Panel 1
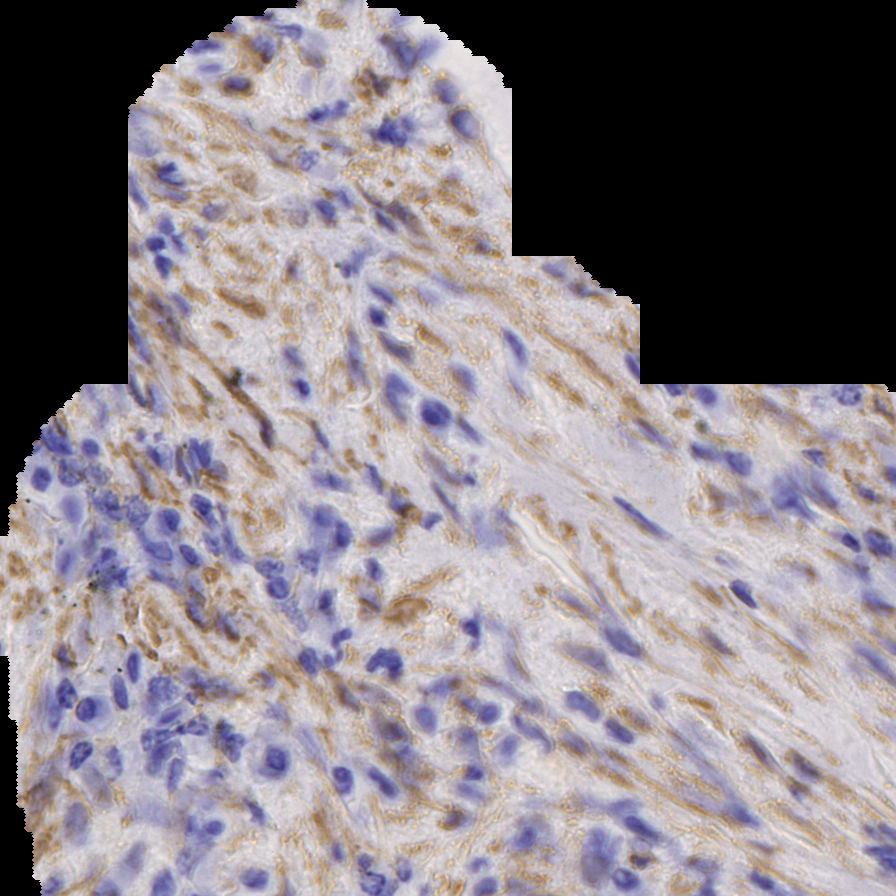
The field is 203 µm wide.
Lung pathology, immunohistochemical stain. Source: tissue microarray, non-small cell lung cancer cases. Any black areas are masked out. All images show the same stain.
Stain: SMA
Tissue: stroma
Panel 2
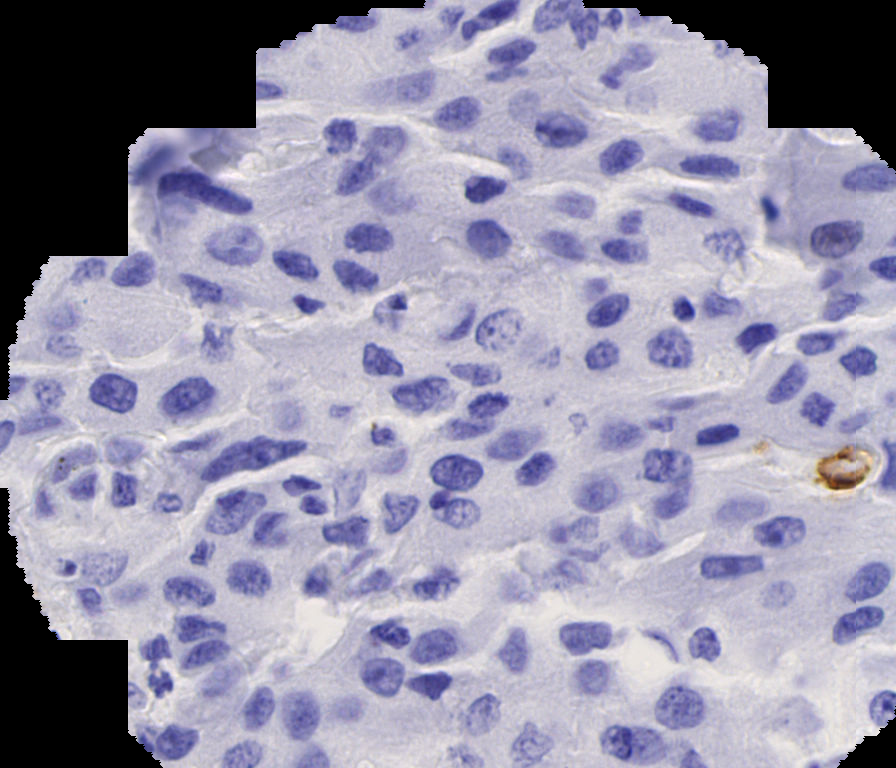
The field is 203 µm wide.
Tissue: tumor
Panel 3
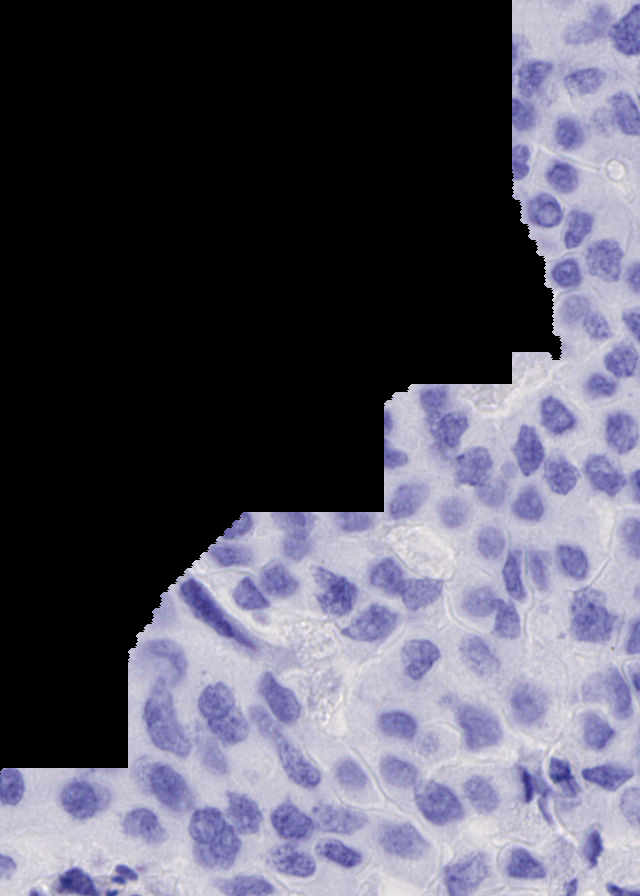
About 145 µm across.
Tissue: tumor